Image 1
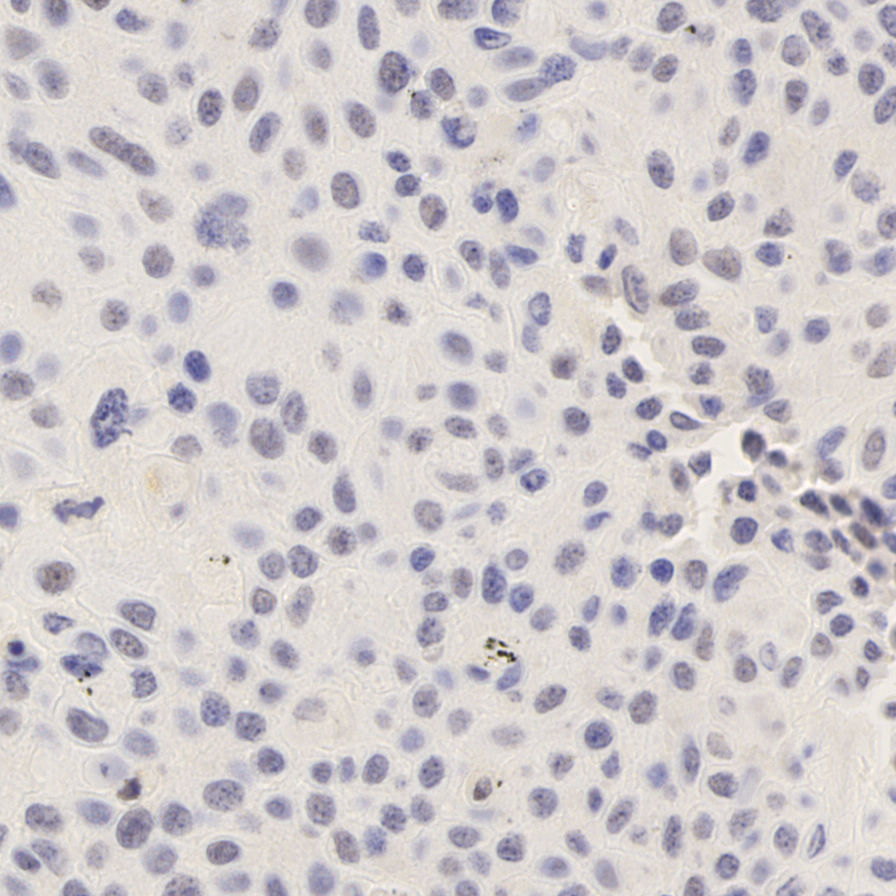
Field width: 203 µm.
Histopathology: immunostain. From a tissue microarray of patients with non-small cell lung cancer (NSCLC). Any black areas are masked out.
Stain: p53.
{"tissue": "tumor"}
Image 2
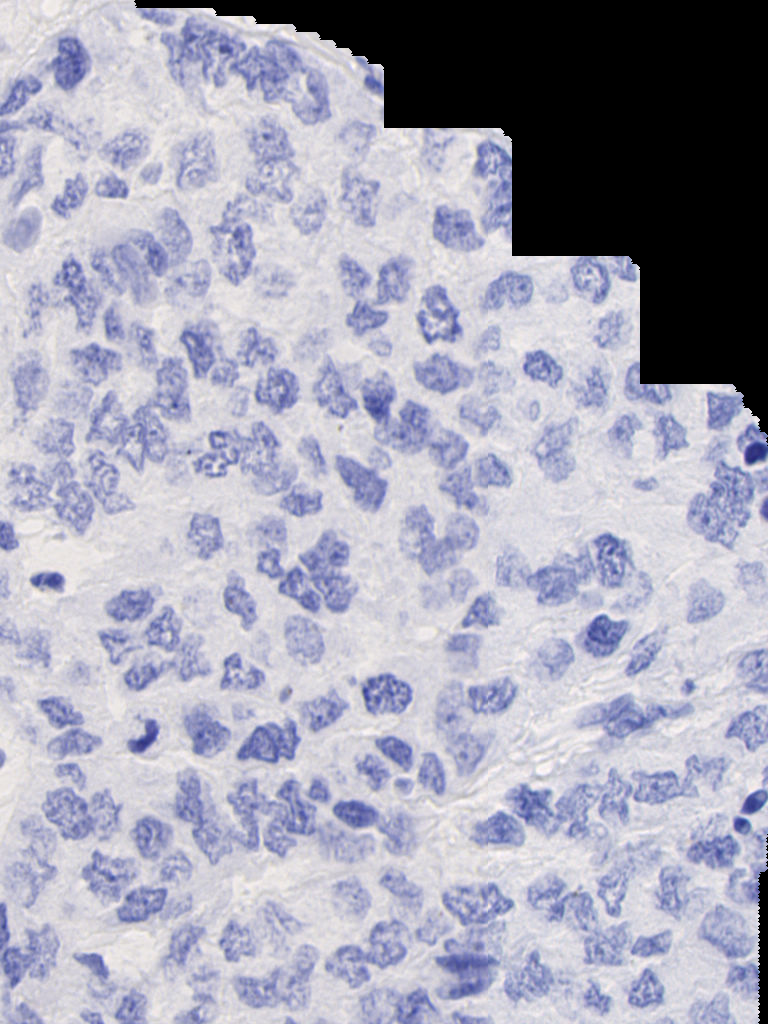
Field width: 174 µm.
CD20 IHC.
{"tissue": "tumor"}
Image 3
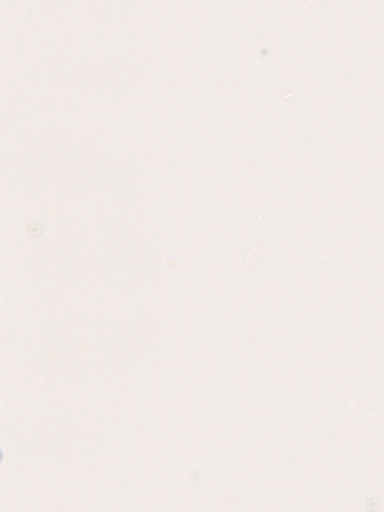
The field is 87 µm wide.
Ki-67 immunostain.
{"tissue": "background"}
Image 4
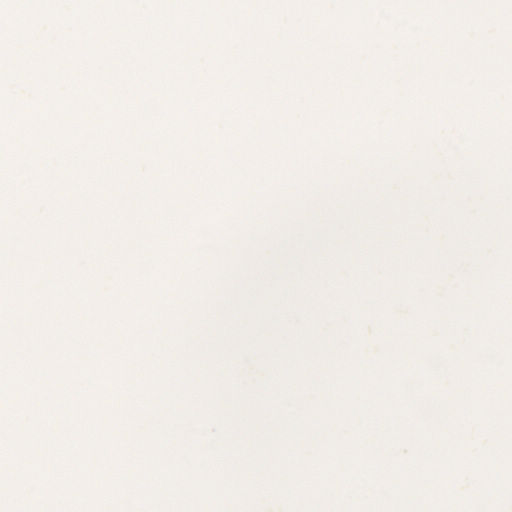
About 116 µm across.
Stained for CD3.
{"tissue": "background"}